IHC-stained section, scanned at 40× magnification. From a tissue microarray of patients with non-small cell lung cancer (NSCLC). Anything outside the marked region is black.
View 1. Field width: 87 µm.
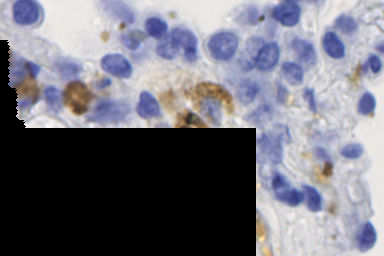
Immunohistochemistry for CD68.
The region was marked as alveoli.
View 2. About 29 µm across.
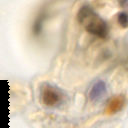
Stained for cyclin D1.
The region was marked as alveoli.
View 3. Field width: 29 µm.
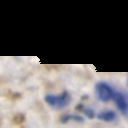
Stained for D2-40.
Tissue type: stromal tissue.
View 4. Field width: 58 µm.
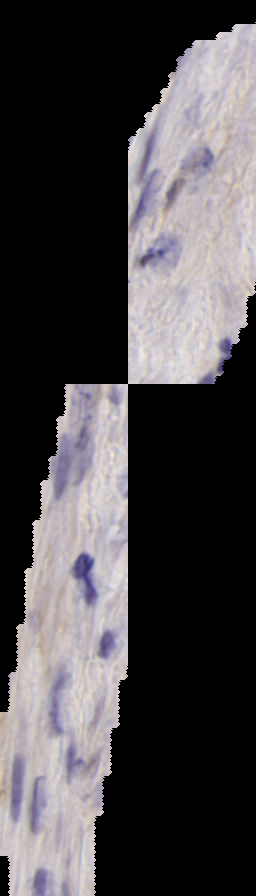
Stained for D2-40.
The region was marked as stromal tissue.